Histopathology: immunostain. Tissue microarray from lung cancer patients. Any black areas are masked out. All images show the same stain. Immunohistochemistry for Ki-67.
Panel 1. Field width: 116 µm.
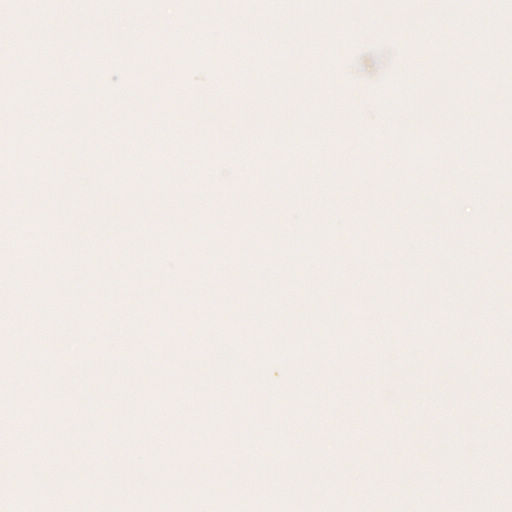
Background.
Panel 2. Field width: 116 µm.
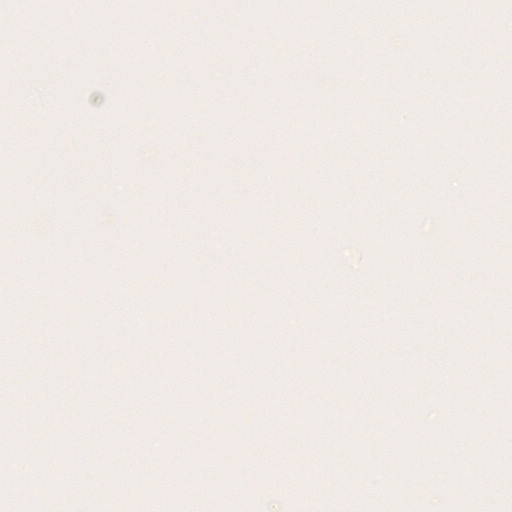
Labeled "background".
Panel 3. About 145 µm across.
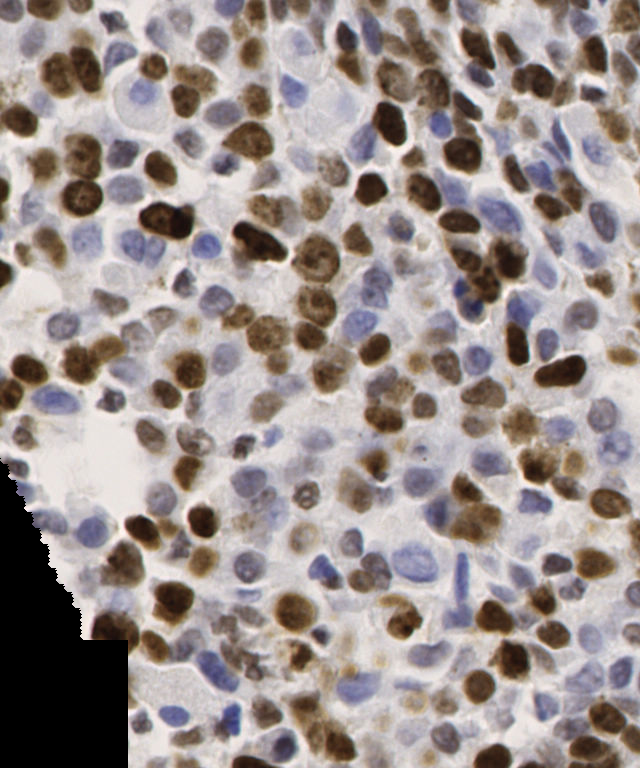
Tumor cells.